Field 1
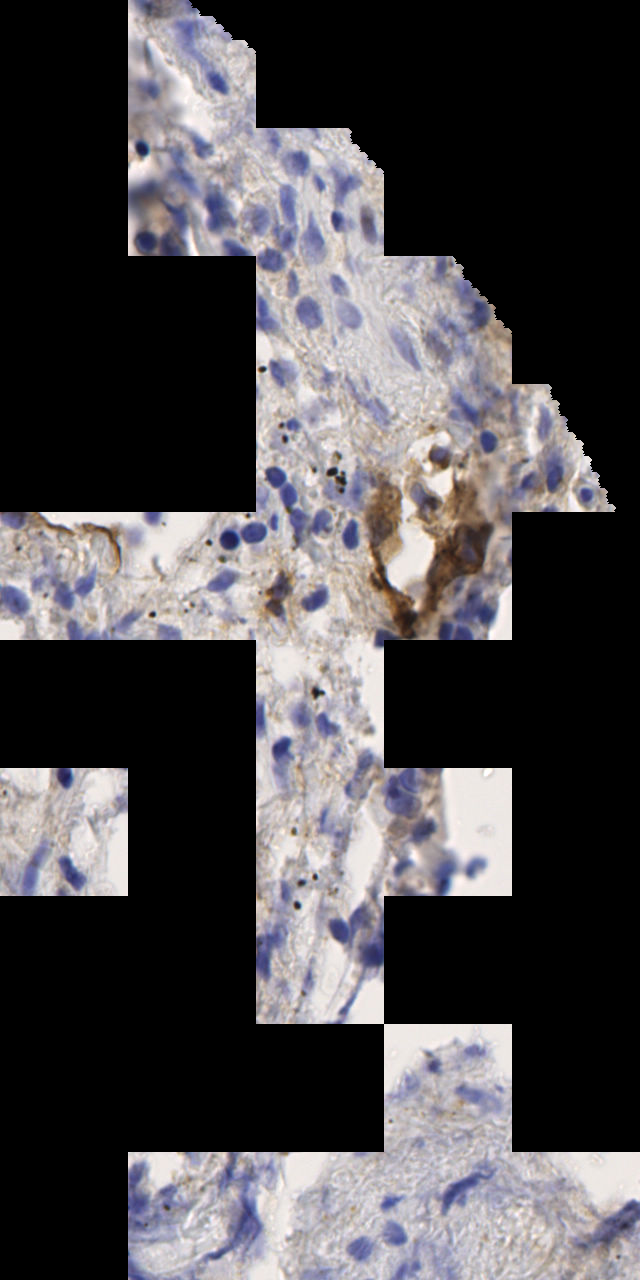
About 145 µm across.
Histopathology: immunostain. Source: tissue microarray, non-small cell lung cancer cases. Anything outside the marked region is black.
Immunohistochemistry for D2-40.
Tissue type: alveolar tissue.
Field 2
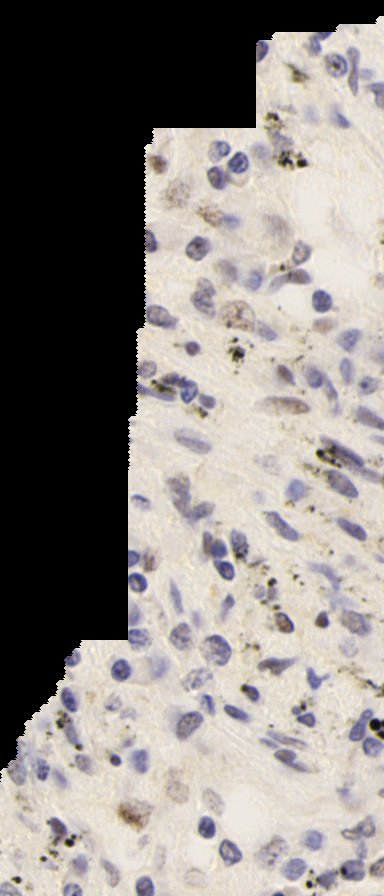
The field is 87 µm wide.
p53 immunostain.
Tissue type: stroma.